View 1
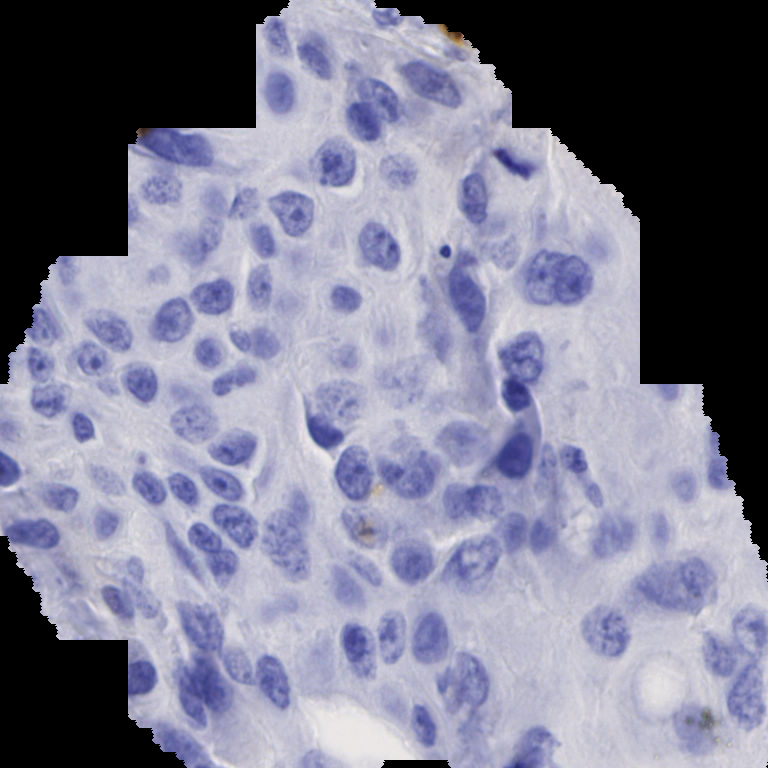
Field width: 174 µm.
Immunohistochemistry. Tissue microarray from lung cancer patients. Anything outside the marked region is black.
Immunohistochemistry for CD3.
{"tissue": "tumor"}
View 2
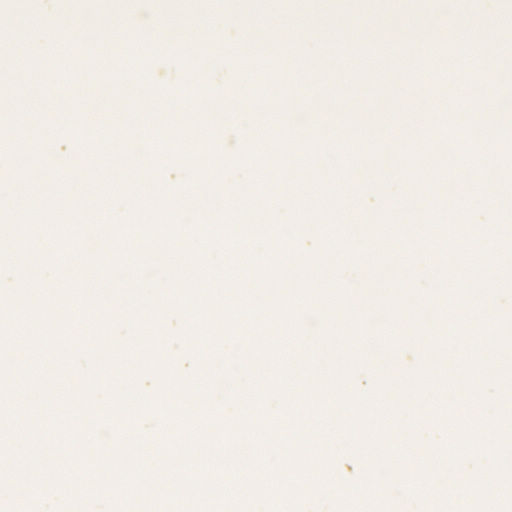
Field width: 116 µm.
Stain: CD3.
{"tissue": "background"}
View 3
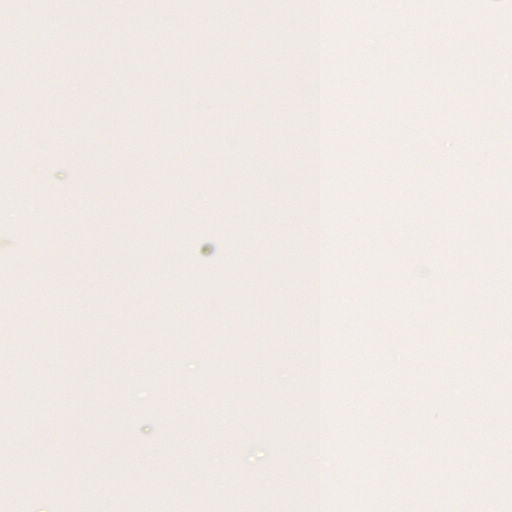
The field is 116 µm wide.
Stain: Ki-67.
{"tissue": "background"}